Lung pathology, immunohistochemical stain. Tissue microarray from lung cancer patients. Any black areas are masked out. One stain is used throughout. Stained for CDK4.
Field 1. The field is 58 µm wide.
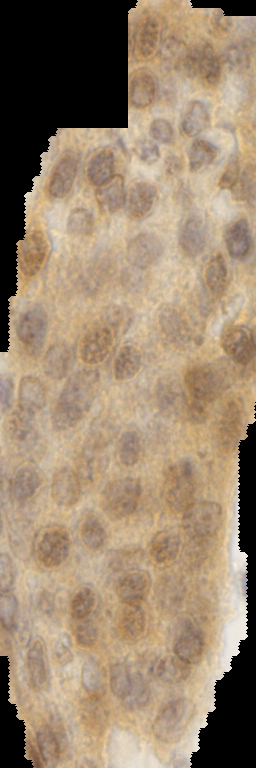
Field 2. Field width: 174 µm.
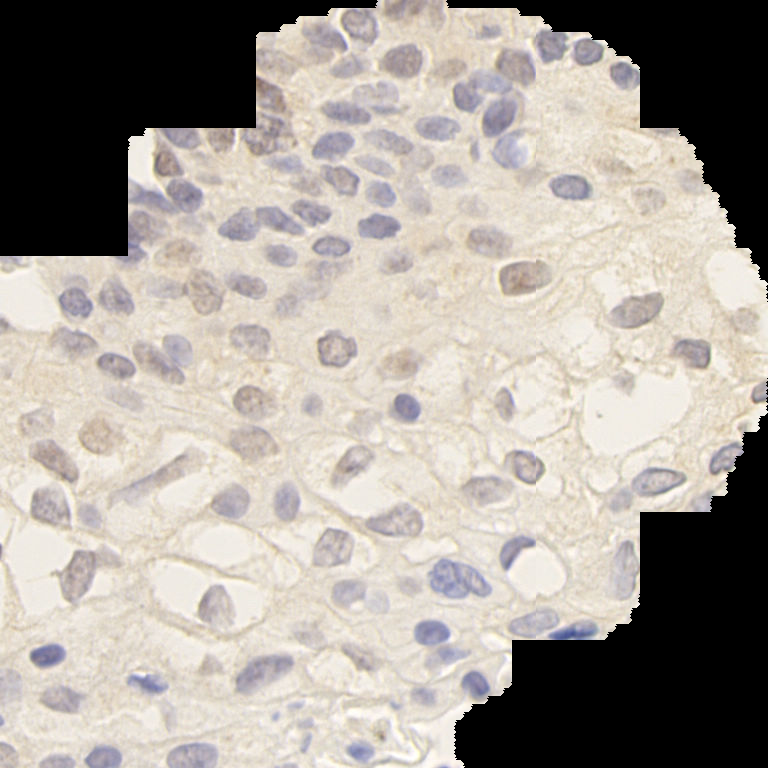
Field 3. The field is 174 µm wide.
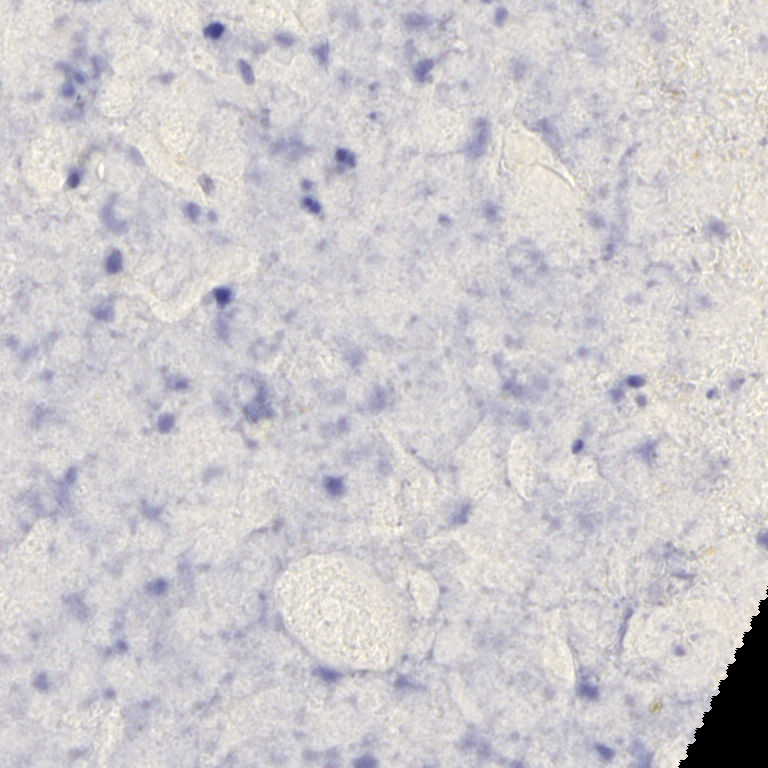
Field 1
Tissue type: tumor.
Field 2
Tumor.
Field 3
This field shows necrotic tissue.